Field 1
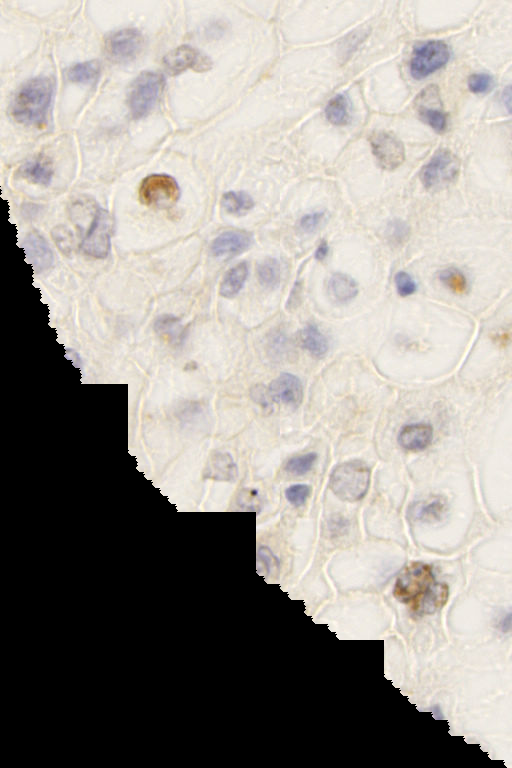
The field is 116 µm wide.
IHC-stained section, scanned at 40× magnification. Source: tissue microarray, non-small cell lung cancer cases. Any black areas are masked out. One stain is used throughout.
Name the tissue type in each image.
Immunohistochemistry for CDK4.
Tumor tissue.
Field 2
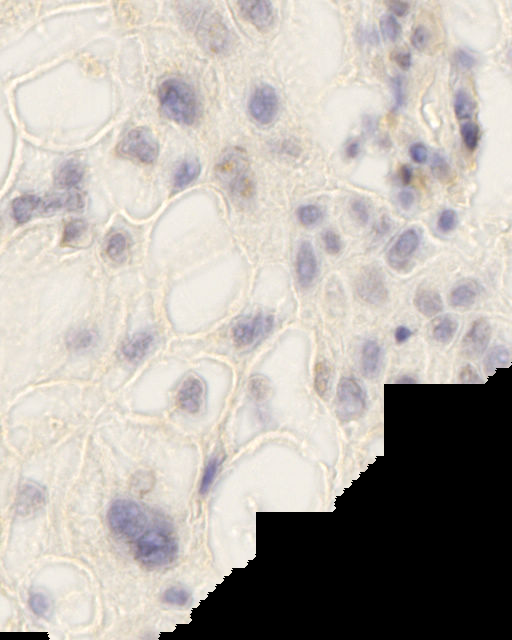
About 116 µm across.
Tumor tissue.
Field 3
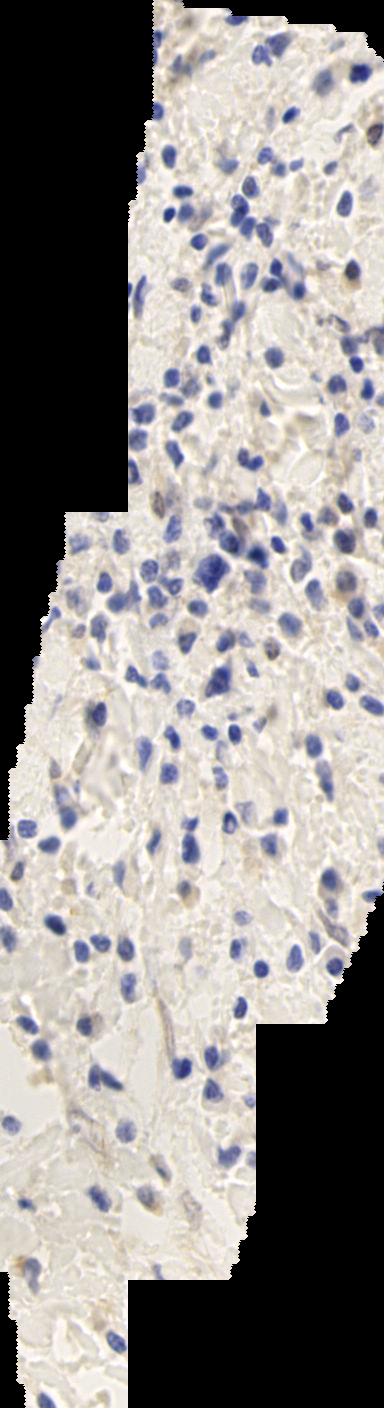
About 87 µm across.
Stroma.
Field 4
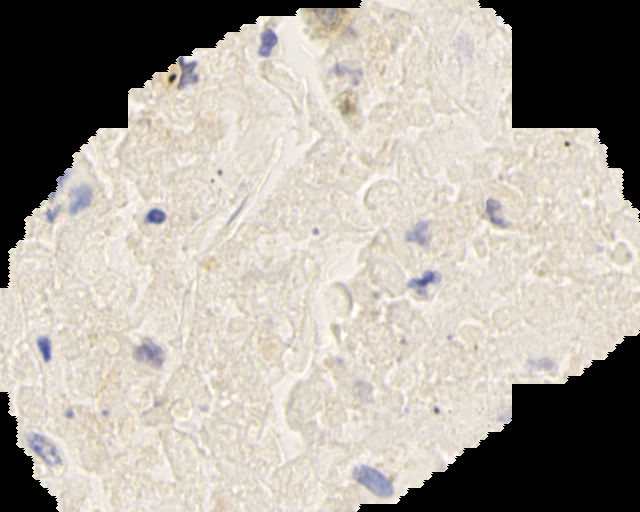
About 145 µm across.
Necrosis.